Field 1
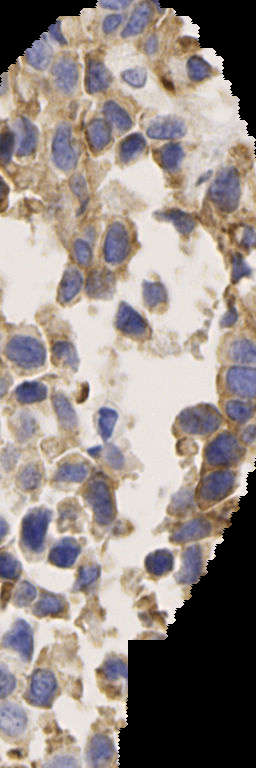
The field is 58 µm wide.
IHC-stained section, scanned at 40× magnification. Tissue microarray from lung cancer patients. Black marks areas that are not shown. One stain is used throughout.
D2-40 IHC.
The field consists mainly of tumor.
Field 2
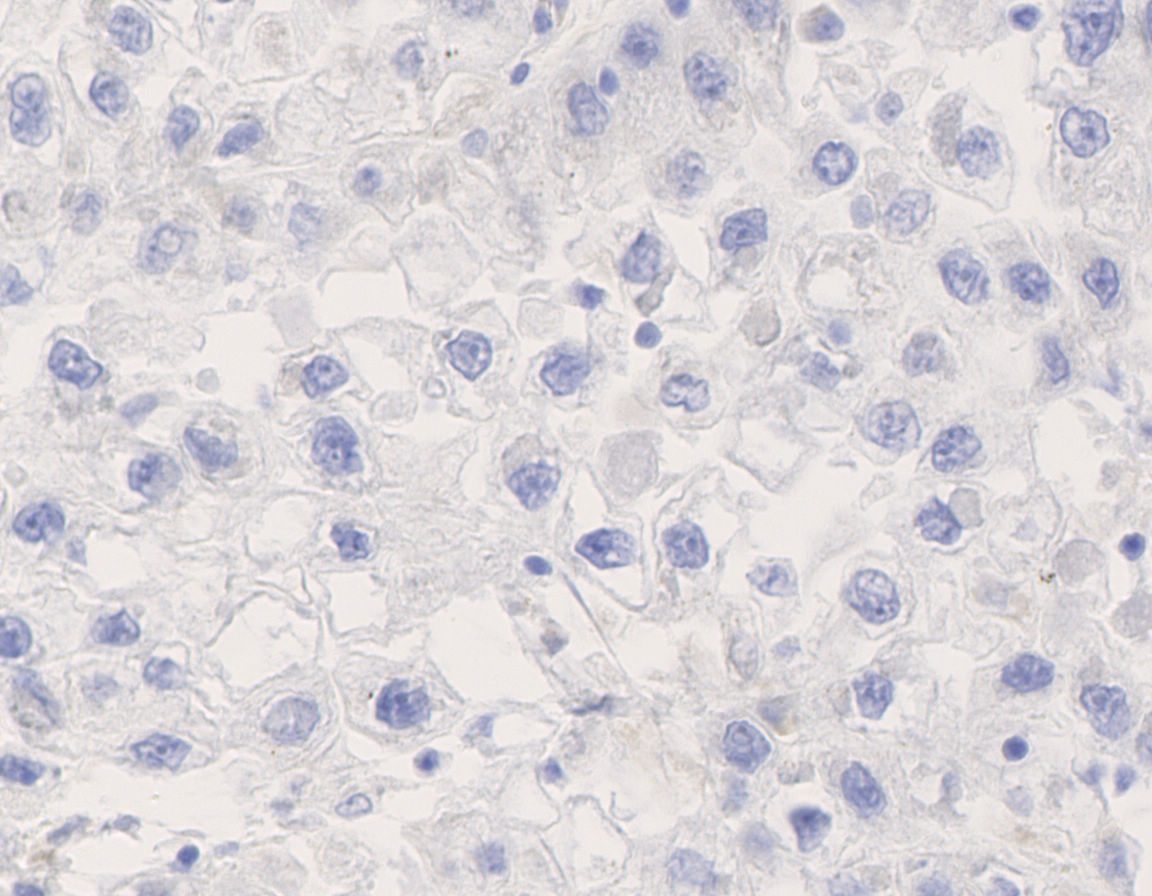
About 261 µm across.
This field shows tumor.
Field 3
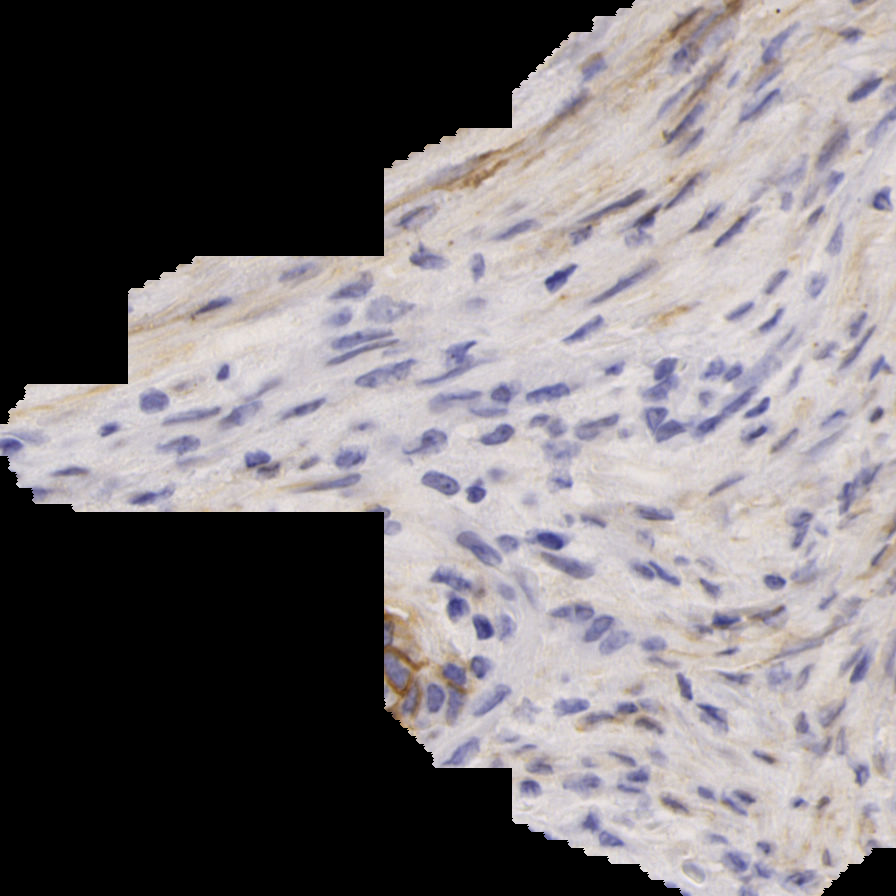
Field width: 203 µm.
The field consists mainly of stroma.